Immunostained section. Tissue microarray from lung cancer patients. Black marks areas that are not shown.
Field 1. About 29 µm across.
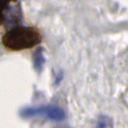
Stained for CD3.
The region was marked as alveoli.
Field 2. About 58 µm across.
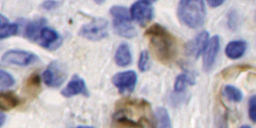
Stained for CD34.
The field consists mainly of alveoli.
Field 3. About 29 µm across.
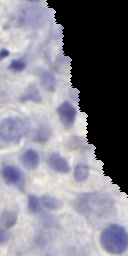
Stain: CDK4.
Necrotic tissue.
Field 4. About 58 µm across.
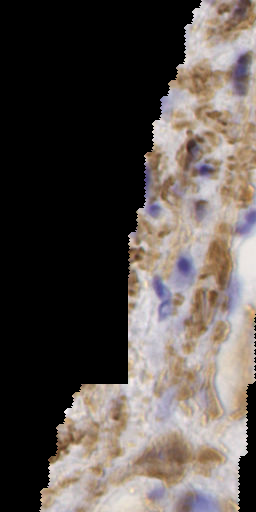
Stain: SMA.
This field shows stroma.